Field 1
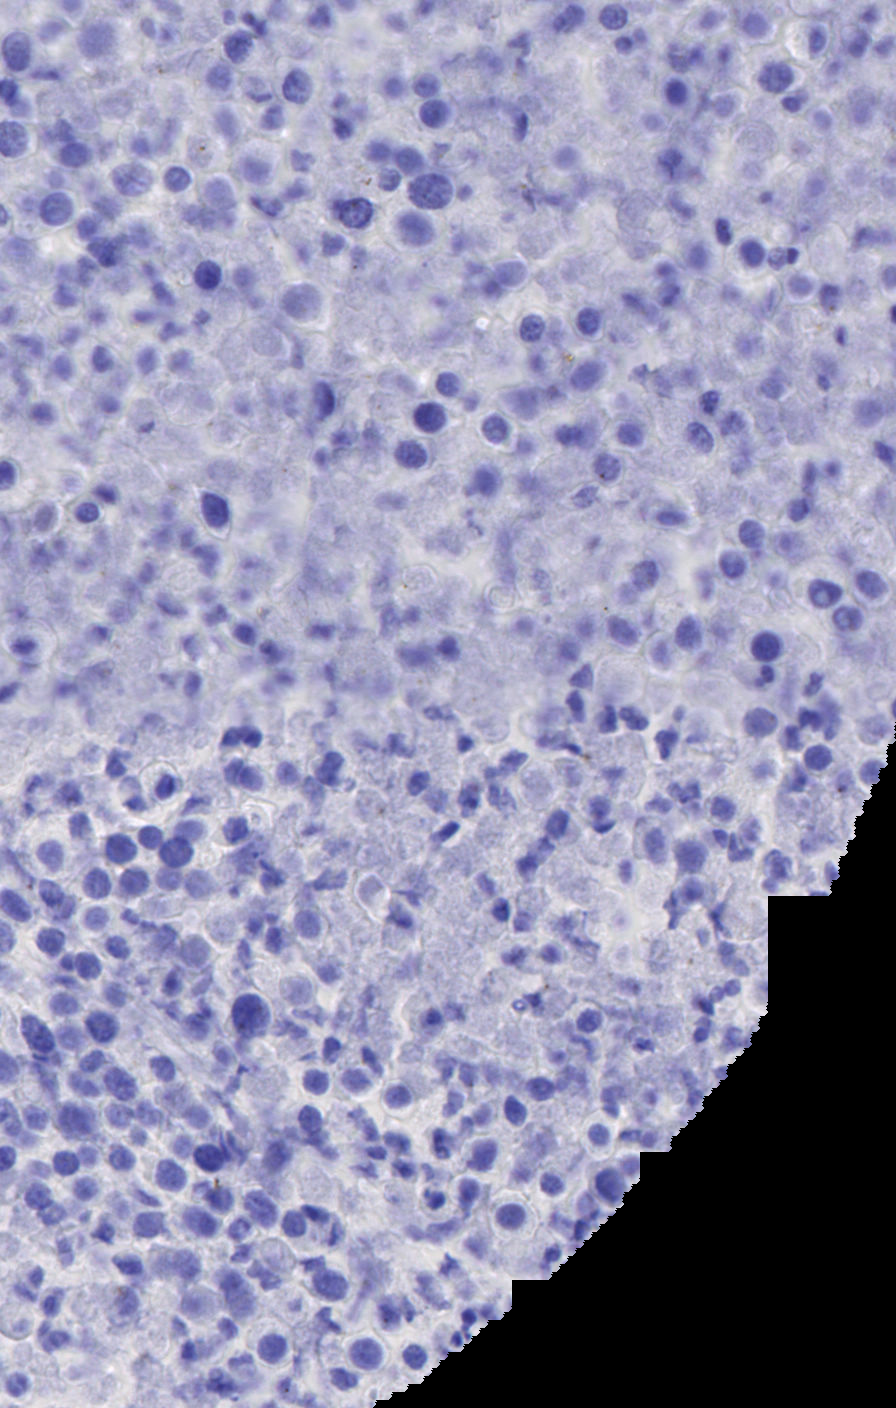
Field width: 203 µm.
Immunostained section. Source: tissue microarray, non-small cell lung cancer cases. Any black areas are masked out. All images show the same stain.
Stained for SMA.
{"tissue": "tumor"}
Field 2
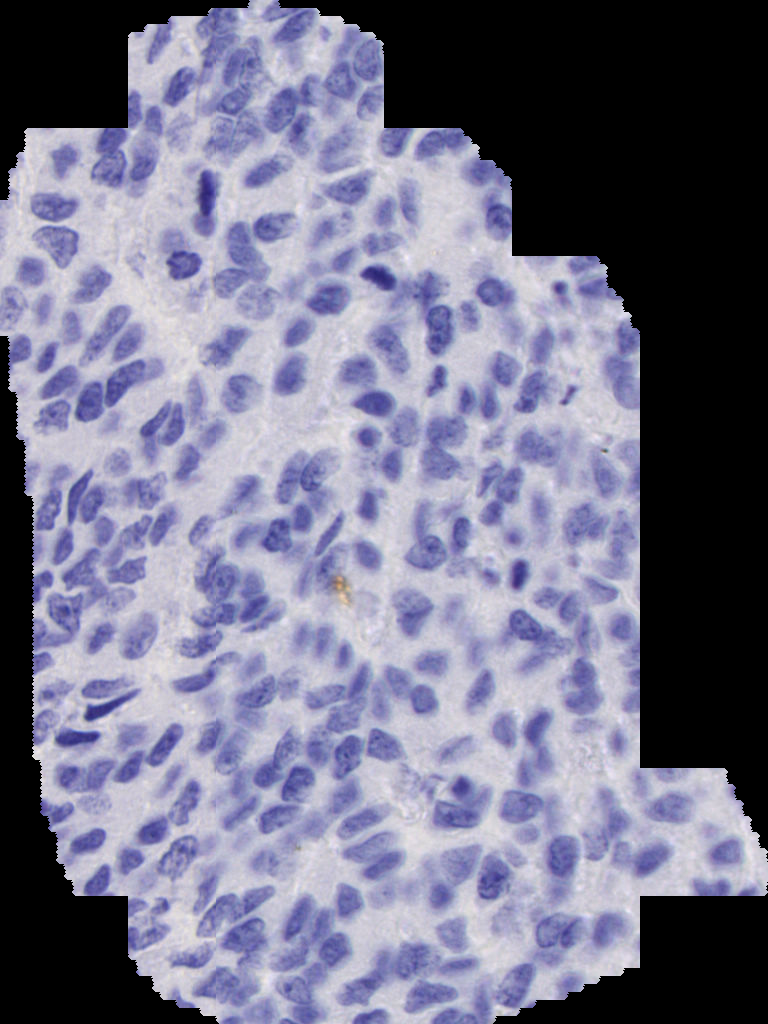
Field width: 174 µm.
{"tissue": "tumor"}